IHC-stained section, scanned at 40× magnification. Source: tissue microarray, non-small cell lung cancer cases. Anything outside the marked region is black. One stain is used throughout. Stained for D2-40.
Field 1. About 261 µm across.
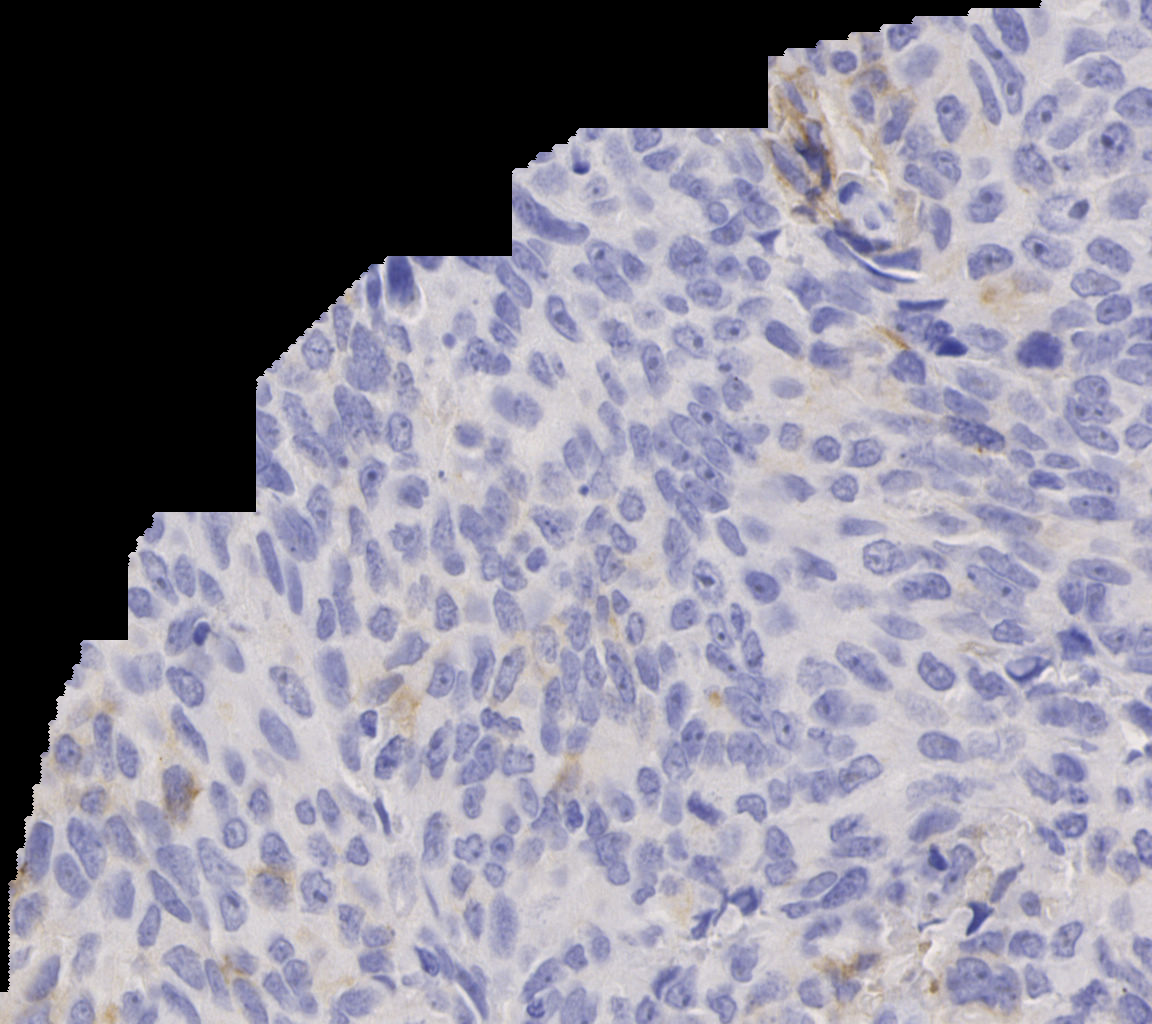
Predominantly tumor tissue.
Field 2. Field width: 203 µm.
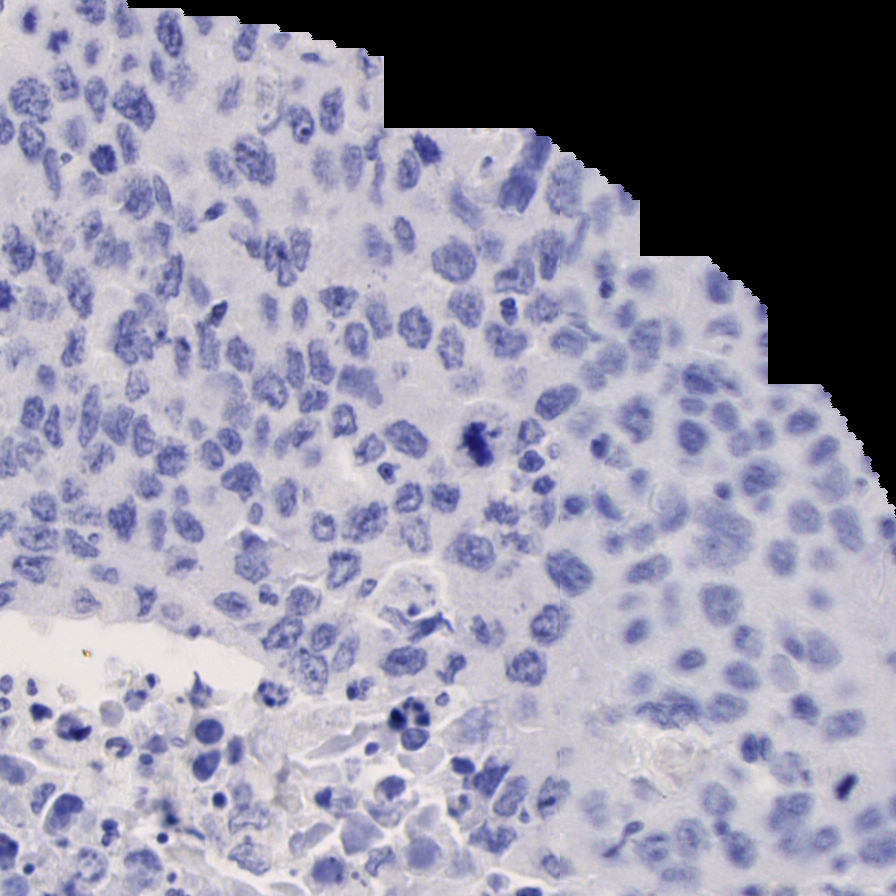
The field consists mainly of tumor tissue.
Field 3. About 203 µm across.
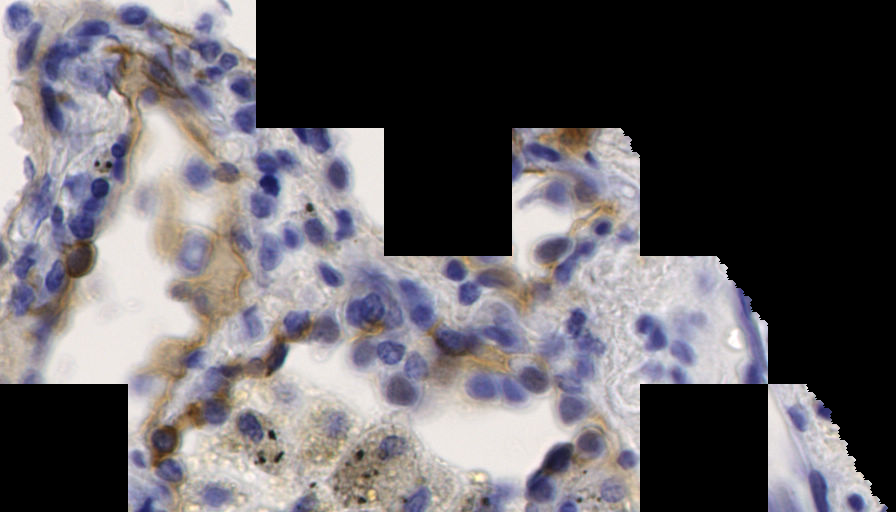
Predominantly alveolar tissue.